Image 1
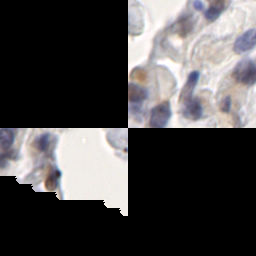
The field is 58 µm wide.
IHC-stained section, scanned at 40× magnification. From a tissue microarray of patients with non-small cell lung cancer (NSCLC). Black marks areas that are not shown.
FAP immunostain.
This field shows alveolar tissue.
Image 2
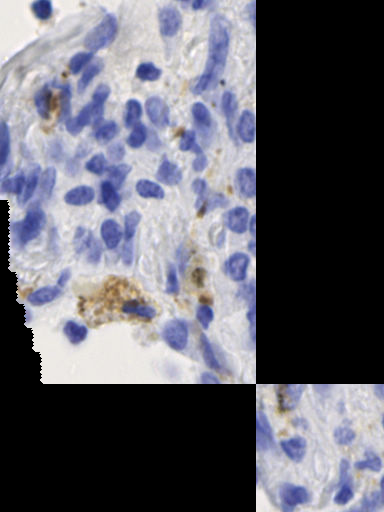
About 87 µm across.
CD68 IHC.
Predominantly alveolar tissue.
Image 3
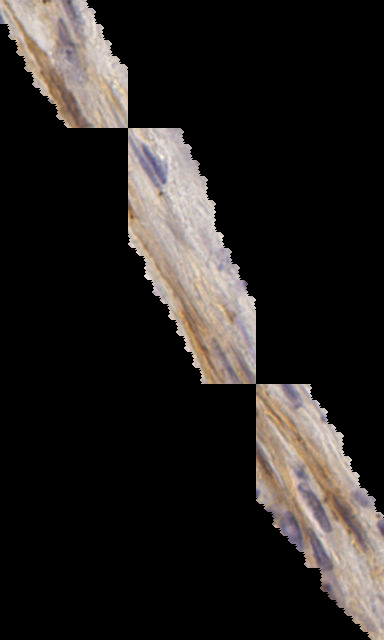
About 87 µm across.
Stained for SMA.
Stromal tissue.